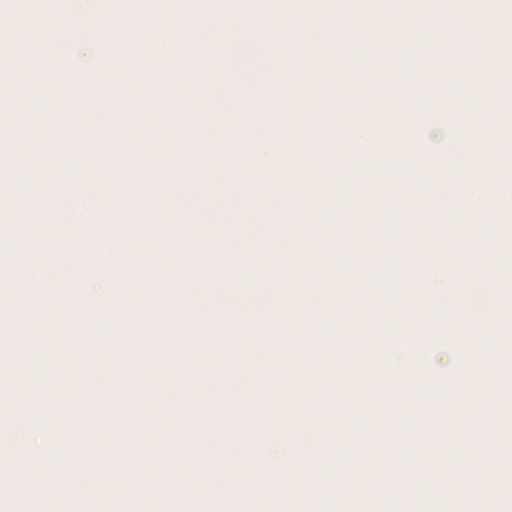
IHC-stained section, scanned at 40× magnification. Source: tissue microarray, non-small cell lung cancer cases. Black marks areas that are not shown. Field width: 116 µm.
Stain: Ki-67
Tissue: background